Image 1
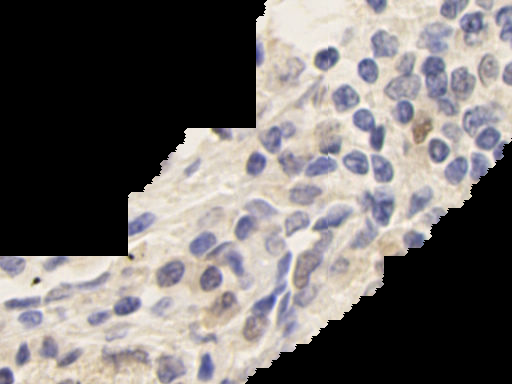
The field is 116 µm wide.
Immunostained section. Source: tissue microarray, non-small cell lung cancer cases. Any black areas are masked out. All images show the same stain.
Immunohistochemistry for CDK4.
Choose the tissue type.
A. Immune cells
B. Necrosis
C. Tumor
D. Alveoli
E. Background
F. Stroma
F. Stroma
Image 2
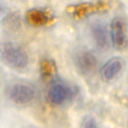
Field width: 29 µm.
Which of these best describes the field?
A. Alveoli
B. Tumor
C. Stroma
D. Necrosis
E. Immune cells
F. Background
A. Alveoli